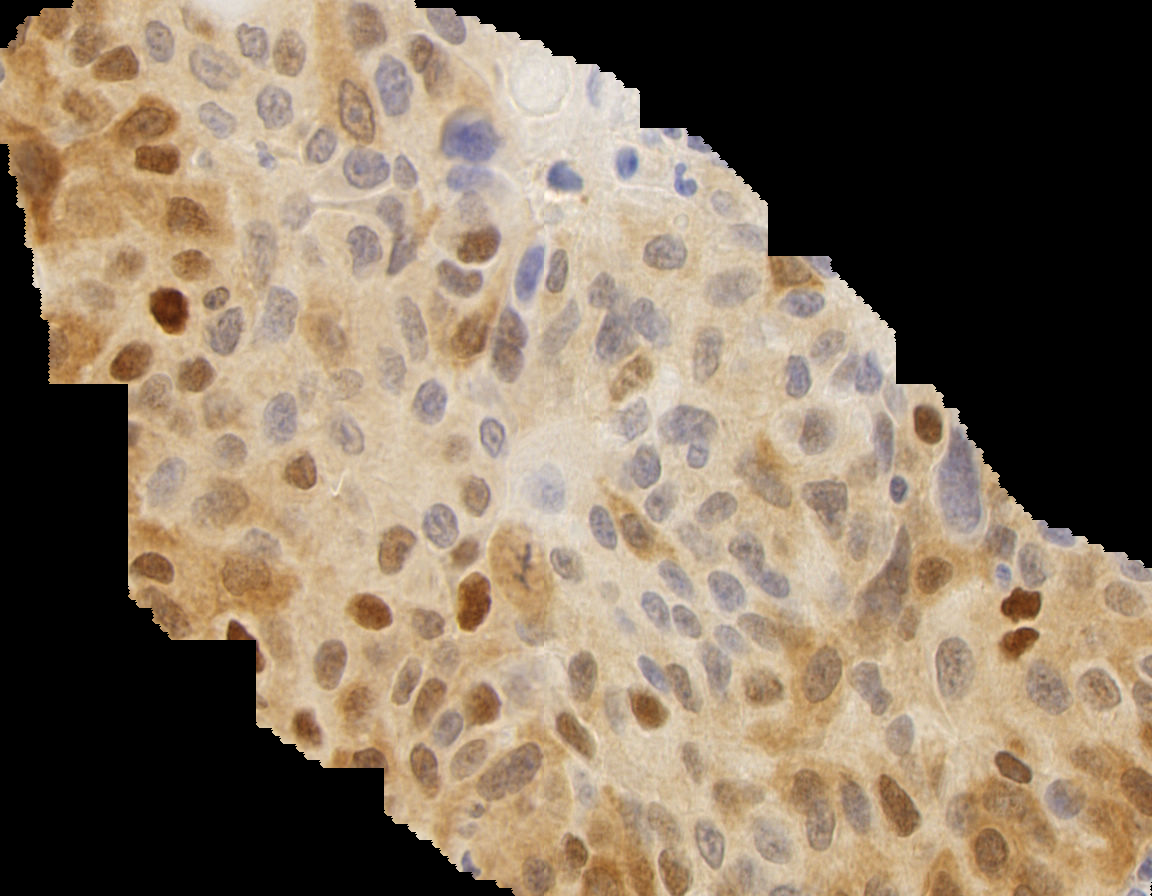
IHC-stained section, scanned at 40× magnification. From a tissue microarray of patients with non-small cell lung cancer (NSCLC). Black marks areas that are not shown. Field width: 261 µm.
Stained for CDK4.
{"tissue": "tumor"}